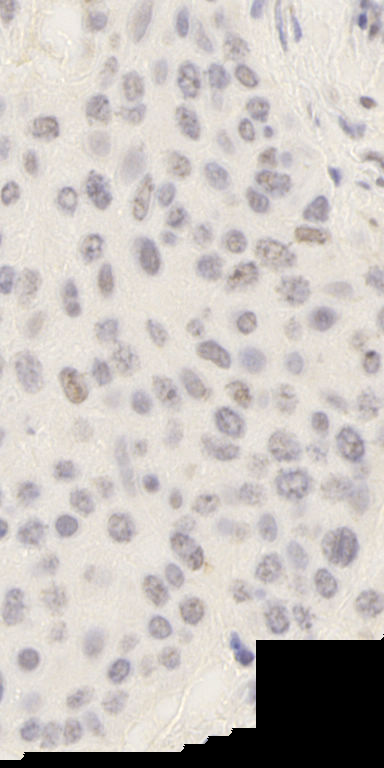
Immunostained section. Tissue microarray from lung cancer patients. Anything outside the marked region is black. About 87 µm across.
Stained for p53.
{"tissue": "tumor"}